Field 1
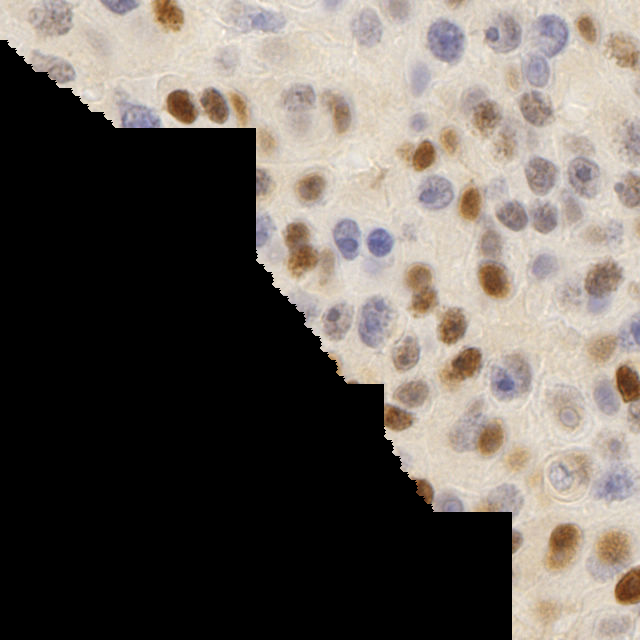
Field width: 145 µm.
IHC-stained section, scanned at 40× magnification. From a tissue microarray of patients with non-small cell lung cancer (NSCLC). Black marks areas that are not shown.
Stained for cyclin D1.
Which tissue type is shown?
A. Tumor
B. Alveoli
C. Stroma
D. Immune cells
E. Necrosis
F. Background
A. Tumor
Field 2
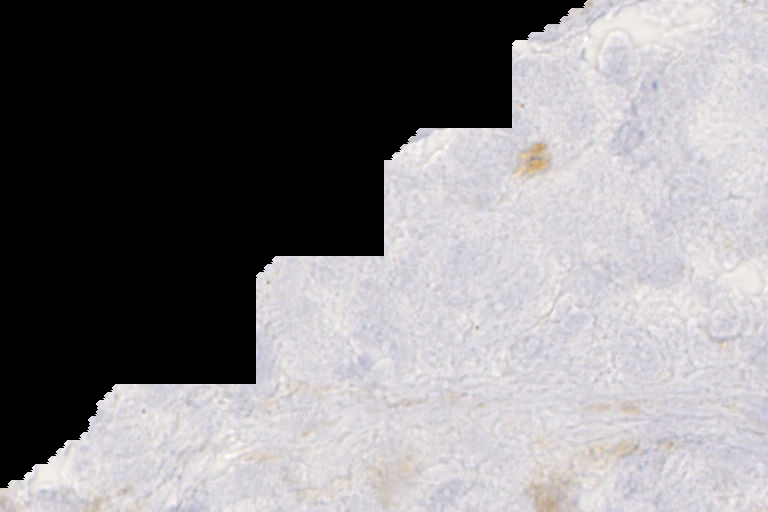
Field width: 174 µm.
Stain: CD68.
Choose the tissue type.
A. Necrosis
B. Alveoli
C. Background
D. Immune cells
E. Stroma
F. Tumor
A. Necrosis